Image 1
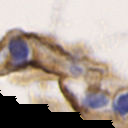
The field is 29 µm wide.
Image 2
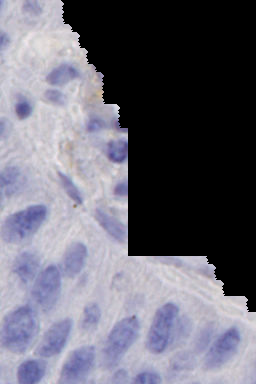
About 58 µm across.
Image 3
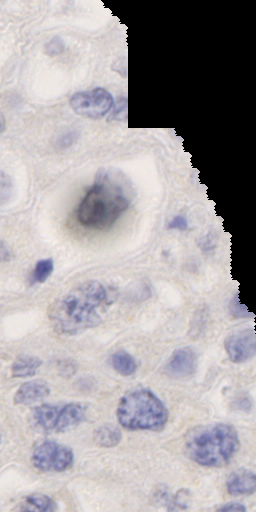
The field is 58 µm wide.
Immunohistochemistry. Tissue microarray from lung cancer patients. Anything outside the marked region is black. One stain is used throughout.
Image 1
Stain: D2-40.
Alveolar tissue.
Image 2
Tumor.
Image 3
Tumor.